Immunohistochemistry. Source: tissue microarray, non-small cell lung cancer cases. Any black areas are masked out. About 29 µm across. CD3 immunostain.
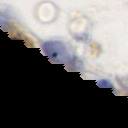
Tissue: alveoli